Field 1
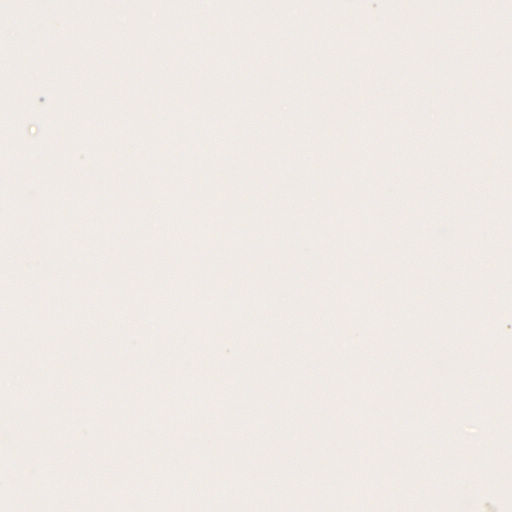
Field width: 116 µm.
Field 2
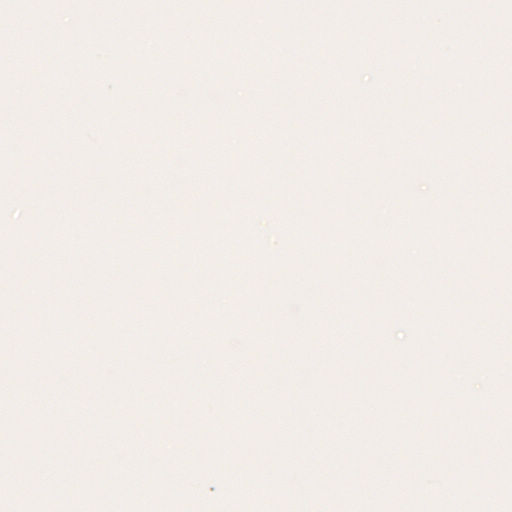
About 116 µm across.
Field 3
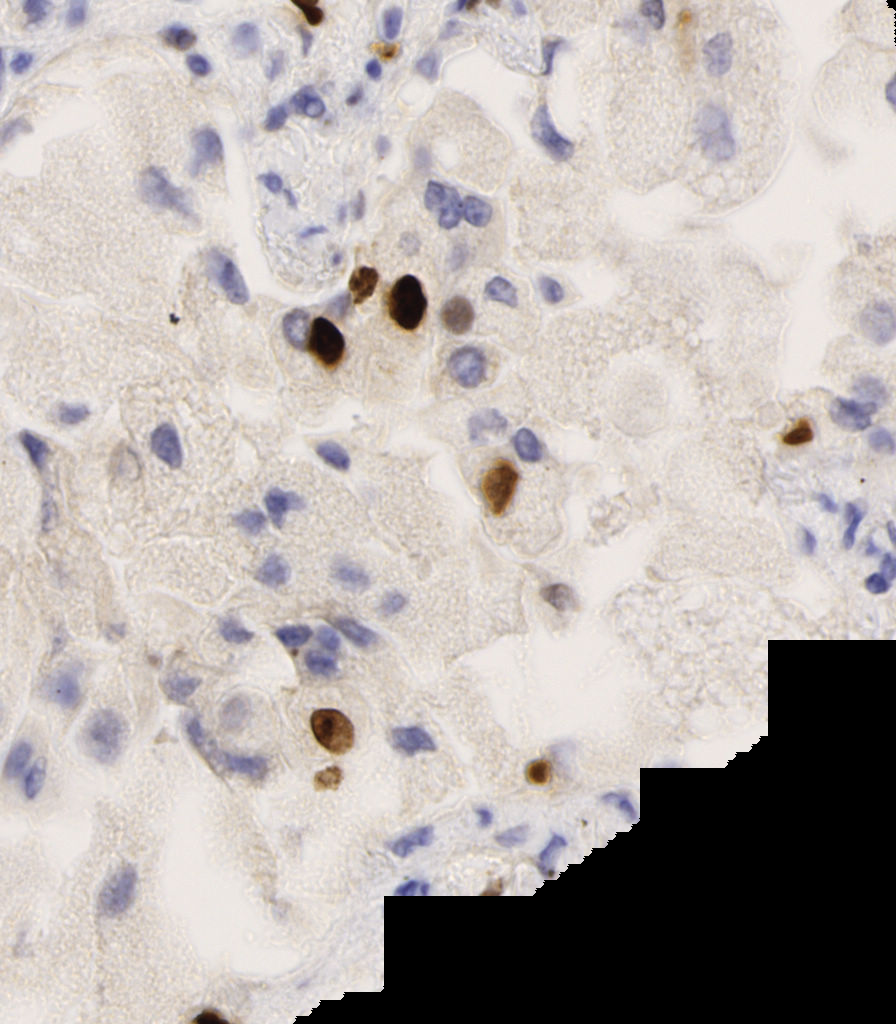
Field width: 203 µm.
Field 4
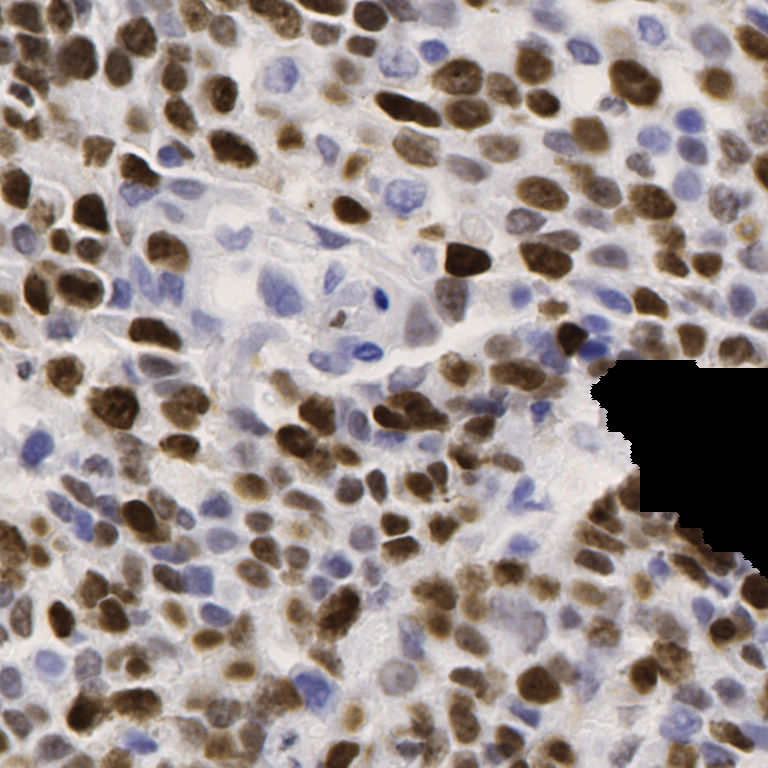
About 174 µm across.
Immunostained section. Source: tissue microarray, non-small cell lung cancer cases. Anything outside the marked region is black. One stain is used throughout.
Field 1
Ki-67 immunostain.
Tissue type: background.
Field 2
Labeled "background".
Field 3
This field shows tumor cells.
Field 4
Tissue type: tumor cells.